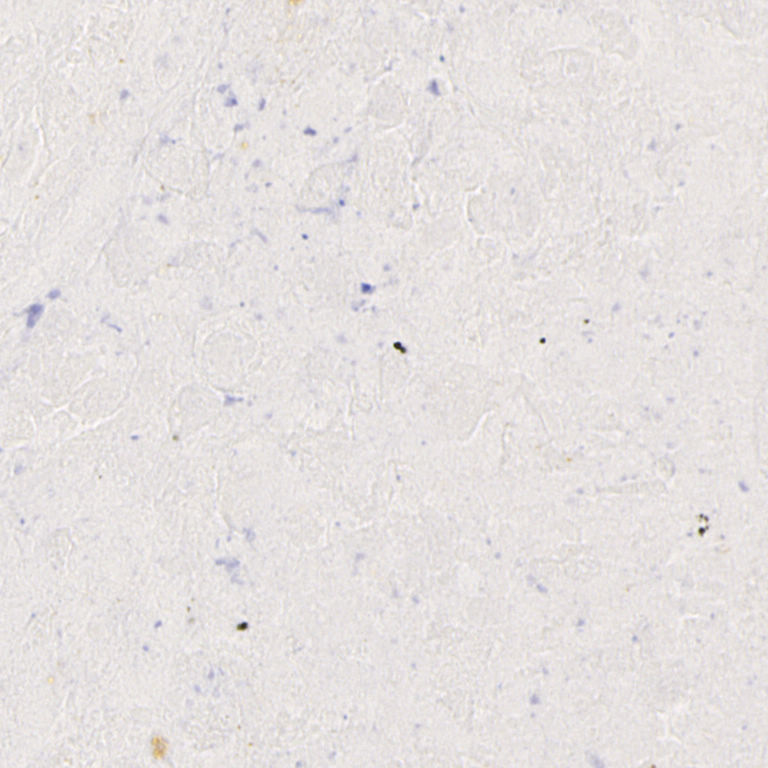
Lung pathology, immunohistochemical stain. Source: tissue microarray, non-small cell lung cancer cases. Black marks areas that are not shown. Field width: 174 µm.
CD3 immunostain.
Necrotic tissue.